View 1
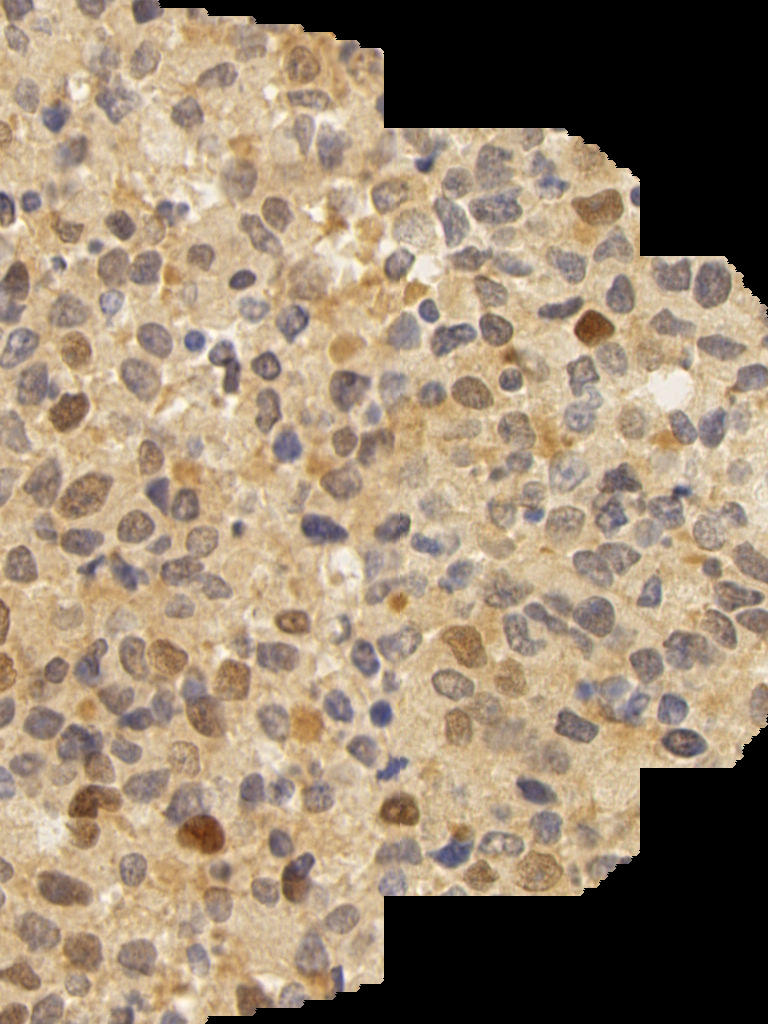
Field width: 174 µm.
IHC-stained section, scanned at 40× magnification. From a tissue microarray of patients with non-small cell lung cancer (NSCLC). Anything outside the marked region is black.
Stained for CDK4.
The region was marked as tumor cells.
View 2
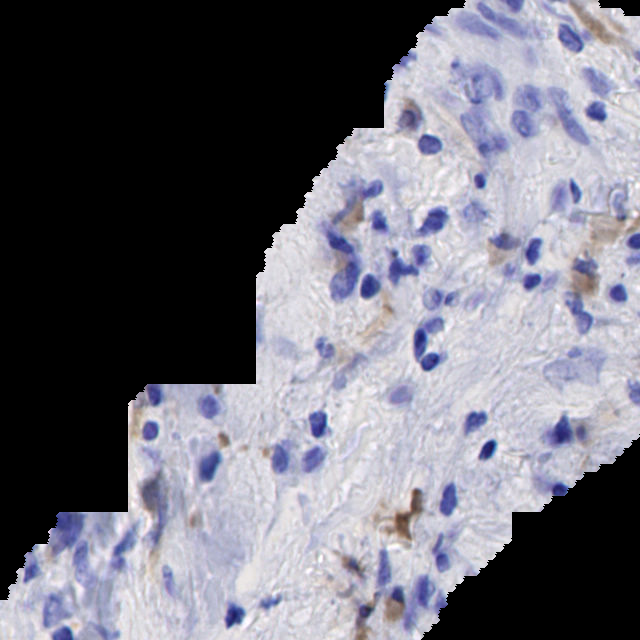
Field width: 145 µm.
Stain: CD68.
Tissue type: stromal tissue.